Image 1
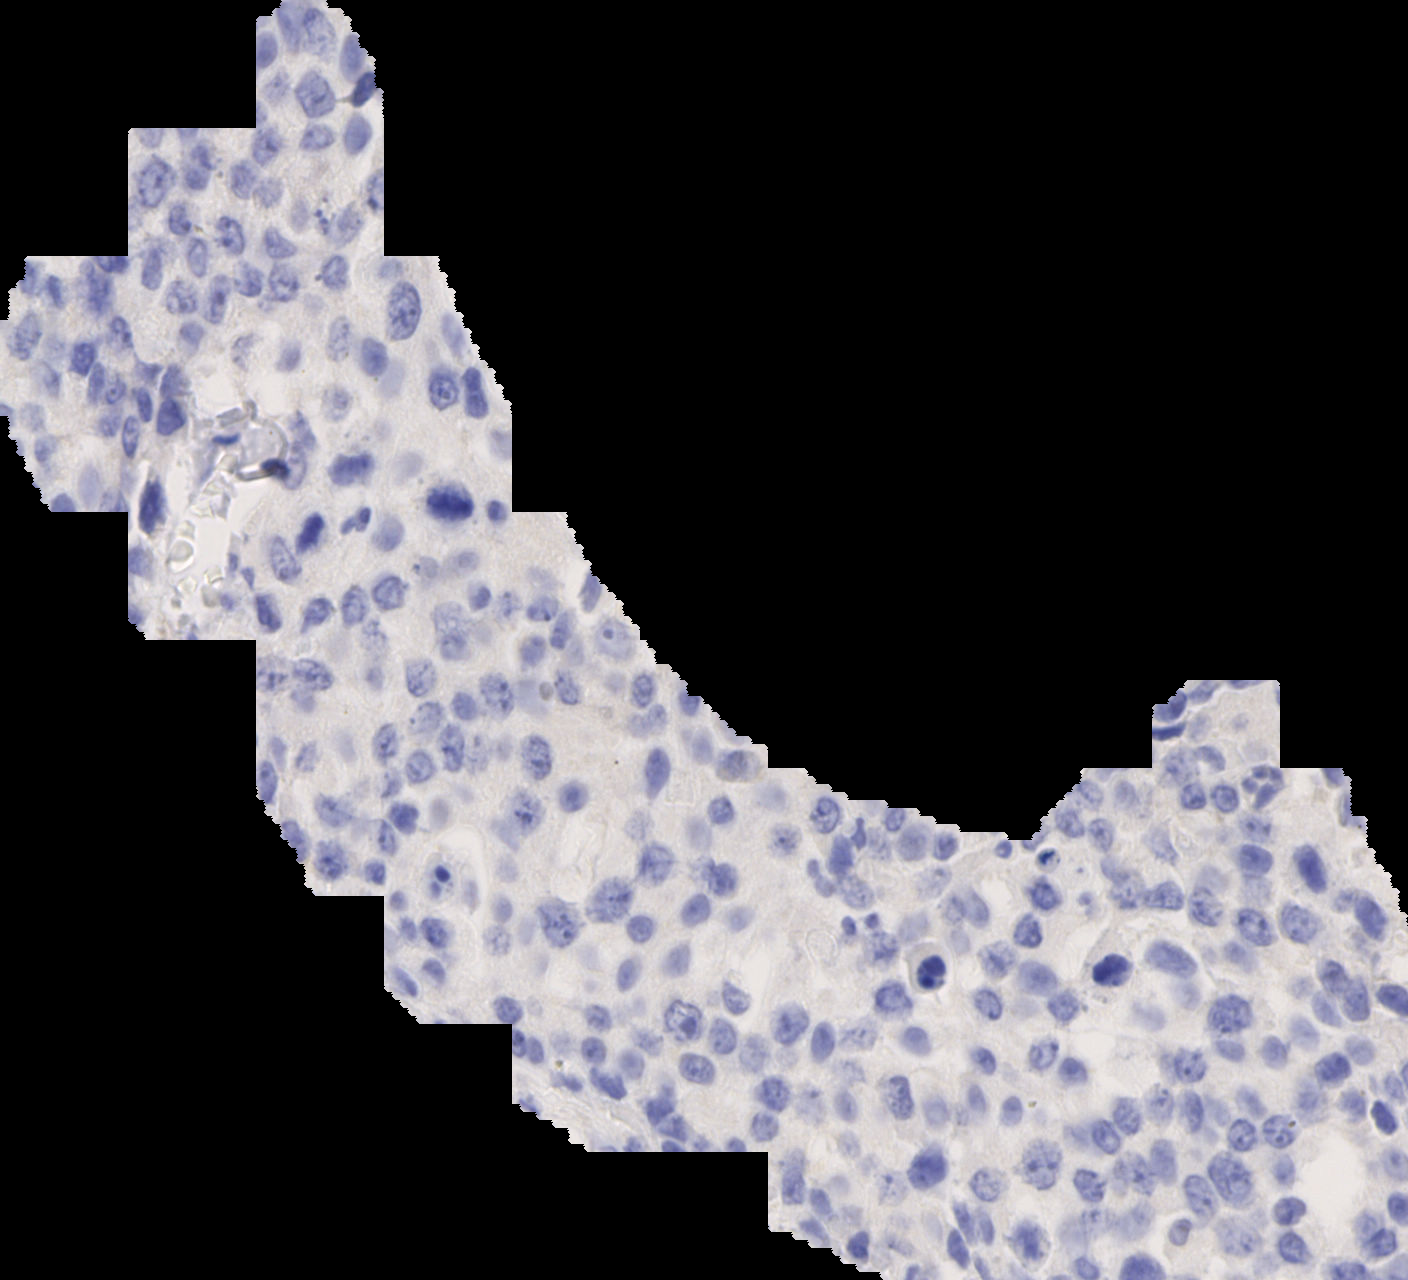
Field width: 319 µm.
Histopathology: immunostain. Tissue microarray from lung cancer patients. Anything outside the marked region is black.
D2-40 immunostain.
Predominantly tumor cells.
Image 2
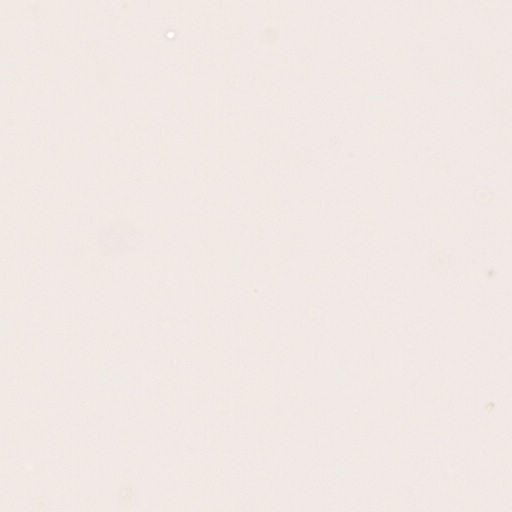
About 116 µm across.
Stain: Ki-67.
Background.
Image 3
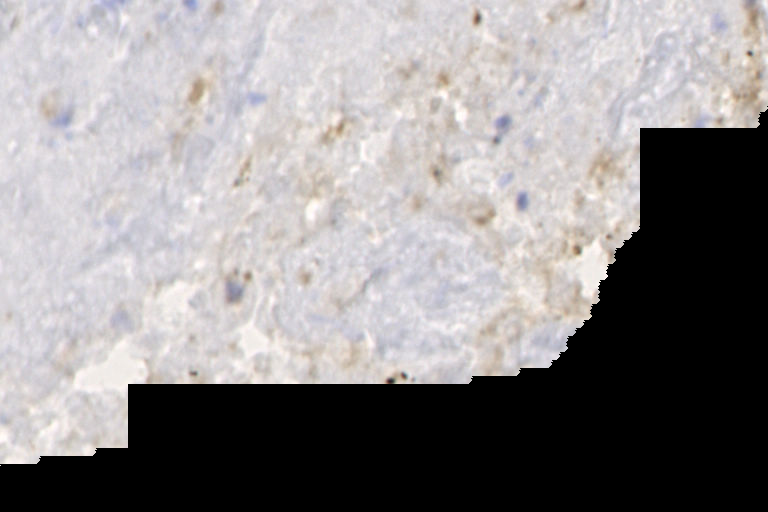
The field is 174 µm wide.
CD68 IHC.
Predominantly necrotic tissue.